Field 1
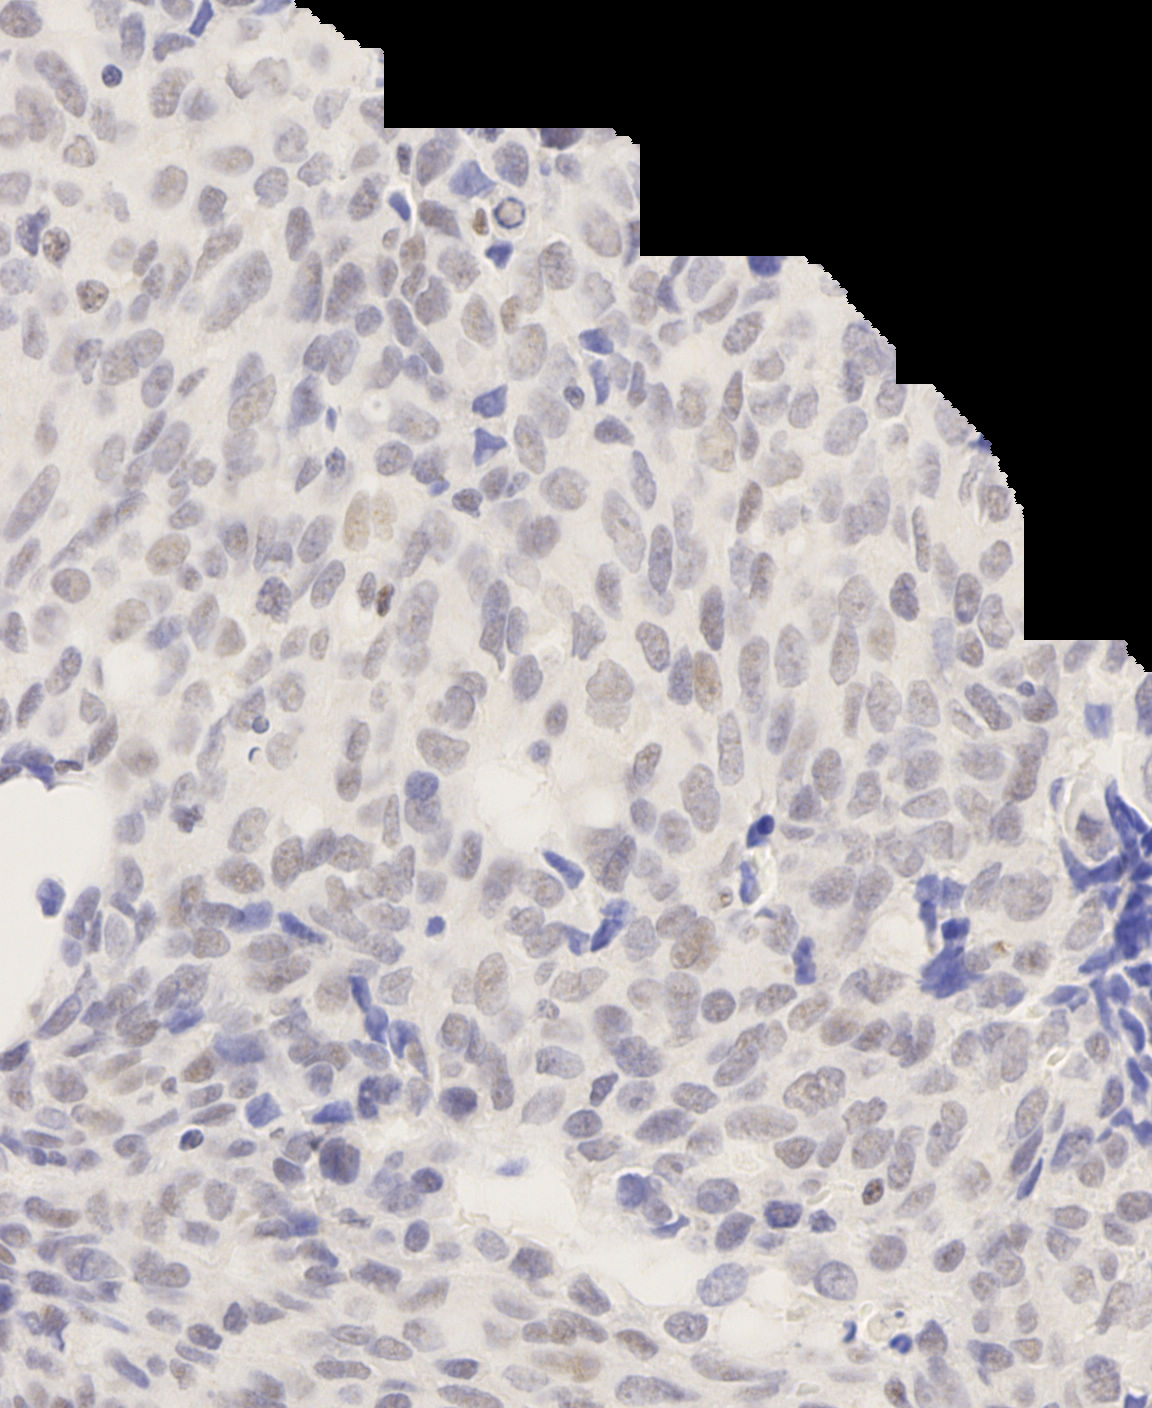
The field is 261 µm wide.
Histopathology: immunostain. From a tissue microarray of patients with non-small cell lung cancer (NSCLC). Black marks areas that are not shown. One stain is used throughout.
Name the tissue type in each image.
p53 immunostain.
Tumor tissue.
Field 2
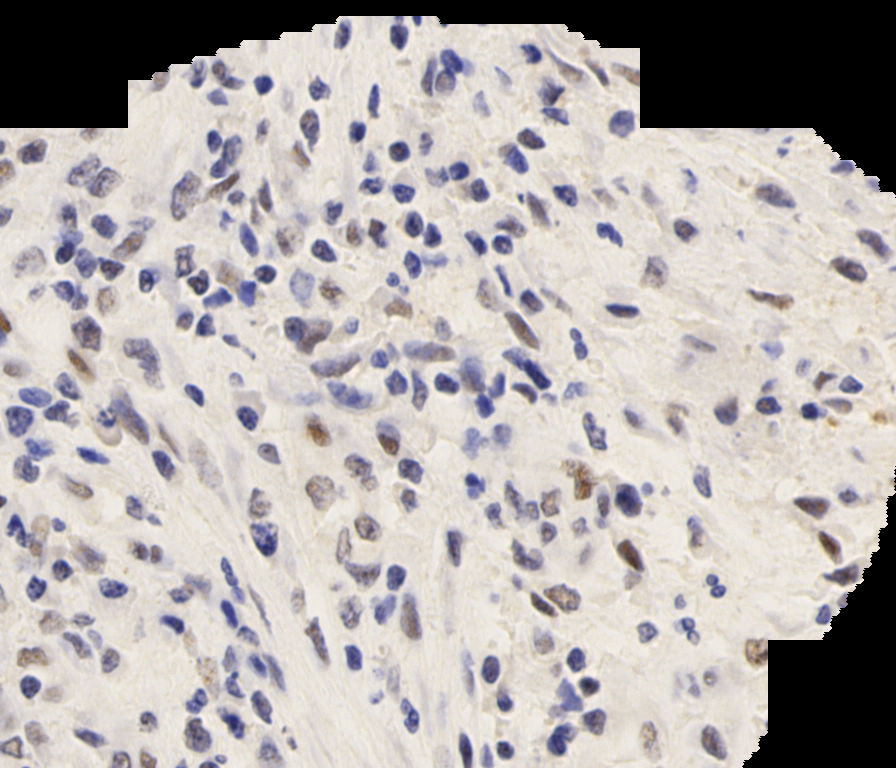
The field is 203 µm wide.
Stroma.
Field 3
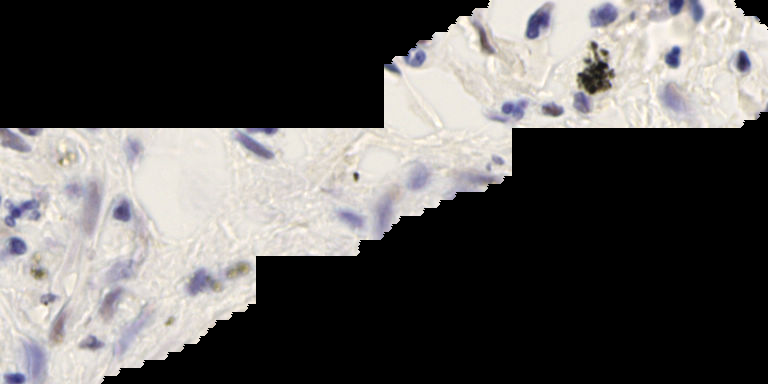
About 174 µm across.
Stroma.